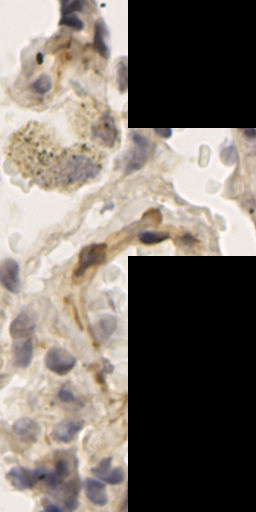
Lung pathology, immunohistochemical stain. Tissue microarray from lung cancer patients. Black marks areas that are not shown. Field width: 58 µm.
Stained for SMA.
Alveolar tissue.